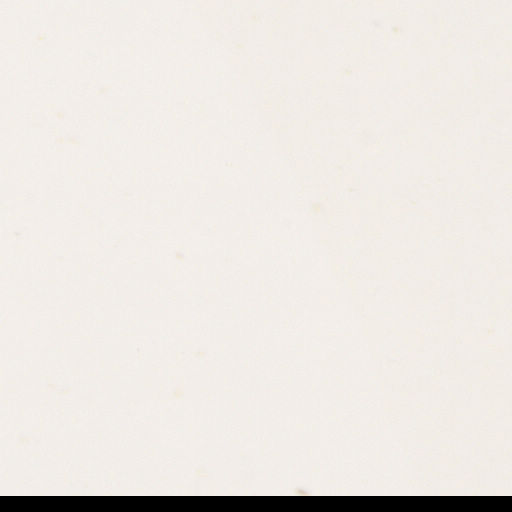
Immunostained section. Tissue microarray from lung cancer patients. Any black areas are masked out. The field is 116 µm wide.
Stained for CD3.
Background.